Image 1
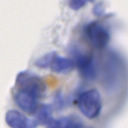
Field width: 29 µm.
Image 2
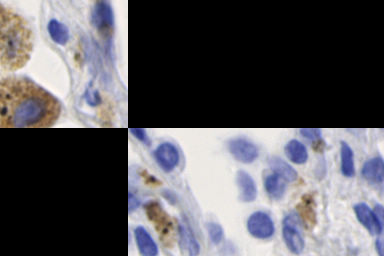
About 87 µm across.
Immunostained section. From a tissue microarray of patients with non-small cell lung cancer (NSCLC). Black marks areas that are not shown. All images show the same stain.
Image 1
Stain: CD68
Tissue: alveoli
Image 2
Tissue: alveoli